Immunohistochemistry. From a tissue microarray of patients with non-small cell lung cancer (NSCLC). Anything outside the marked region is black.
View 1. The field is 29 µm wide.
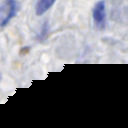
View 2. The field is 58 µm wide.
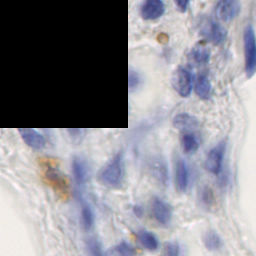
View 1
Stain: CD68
Tissue: alveoli
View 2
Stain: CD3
Tissue: alveoli